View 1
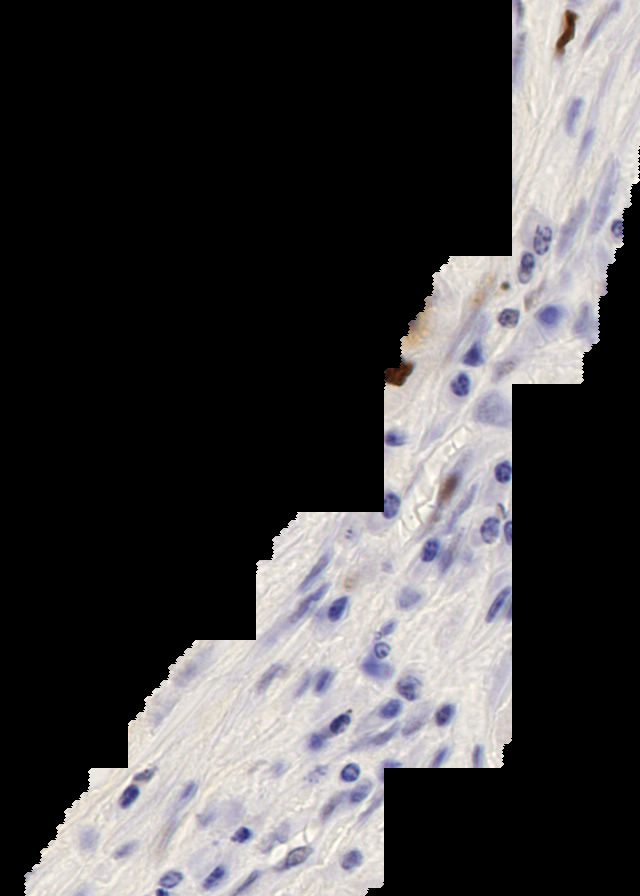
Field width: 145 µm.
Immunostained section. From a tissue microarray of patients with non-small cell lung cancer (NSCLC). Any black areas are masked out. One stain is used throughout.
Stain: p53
Tissue: stroma
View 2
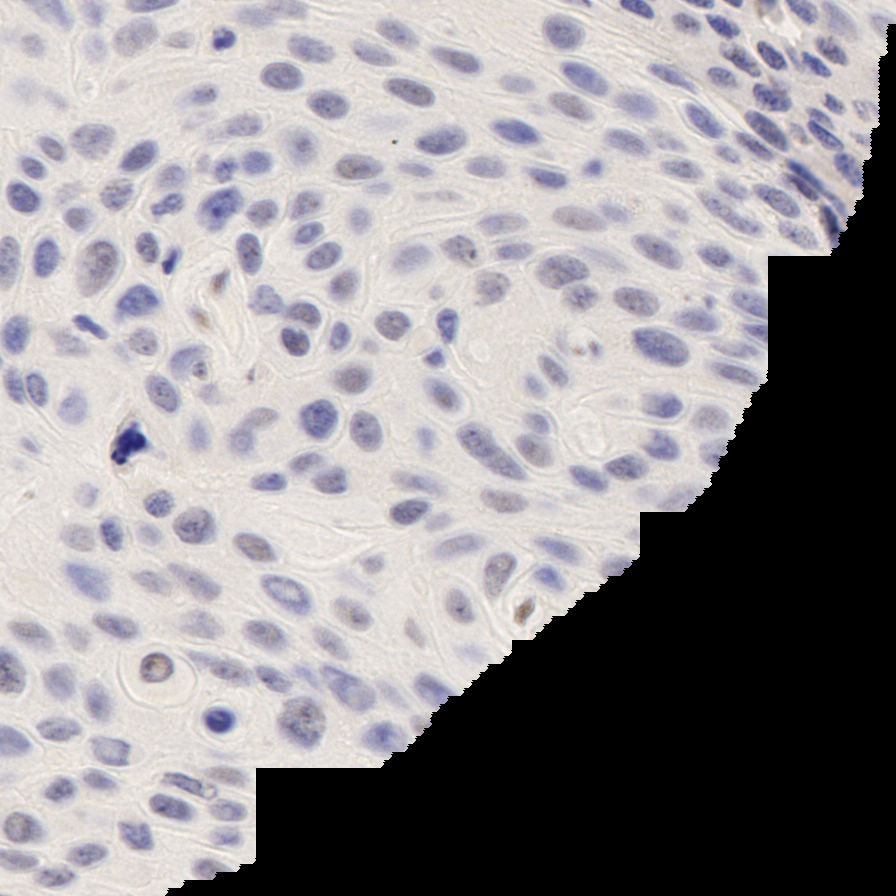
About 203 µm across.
Tissue: tumor